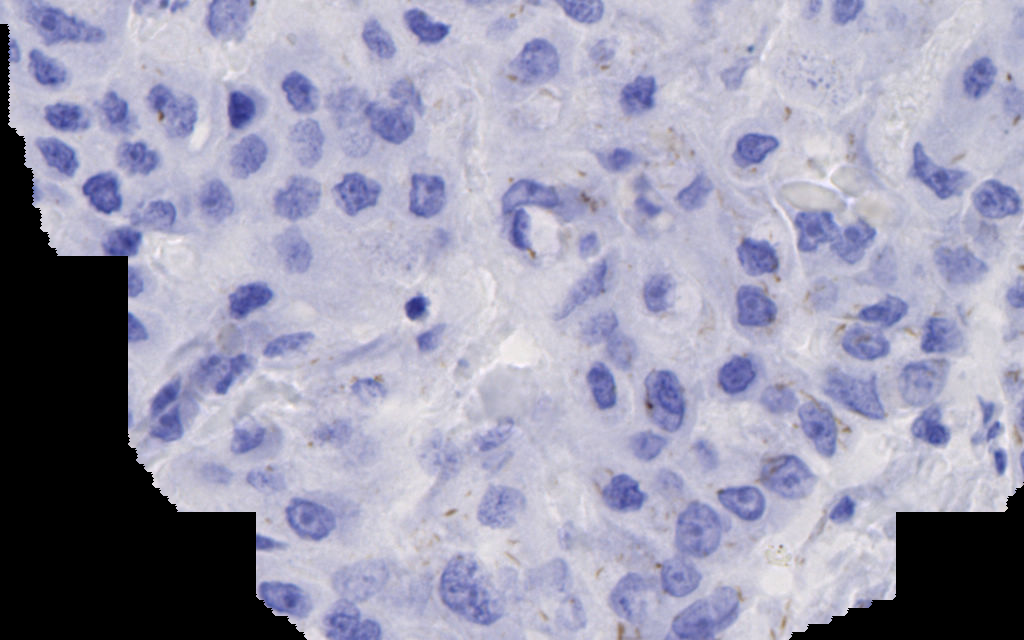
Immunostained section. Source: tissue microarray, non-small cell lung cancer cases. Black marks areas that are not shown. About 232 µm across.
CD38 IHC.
{"tissue": "tumor"}